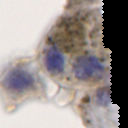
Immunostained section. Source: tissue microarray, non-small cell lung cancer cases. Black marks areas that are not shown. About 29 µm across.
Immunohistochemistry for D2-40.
Predominantly alveoli.